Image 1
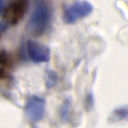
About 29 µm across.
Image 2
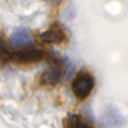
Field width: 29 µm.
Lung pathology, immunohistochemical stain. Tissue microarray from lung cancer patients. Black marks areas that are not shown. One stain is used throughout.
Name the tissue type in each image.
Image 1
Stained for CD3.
Alveoli.
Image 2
Alveoli.